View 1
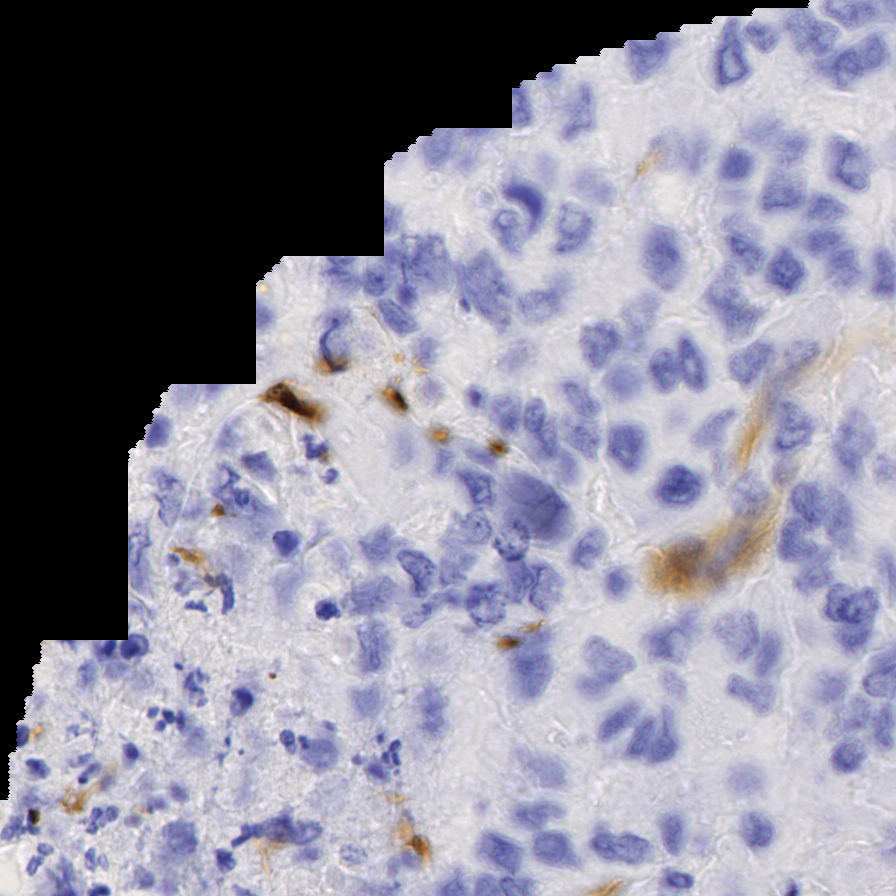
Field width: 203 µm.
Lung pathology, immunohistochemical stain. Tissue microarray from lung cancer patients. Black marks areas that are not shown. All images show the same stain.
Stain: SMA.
The field consists mainly of tumor tissue.
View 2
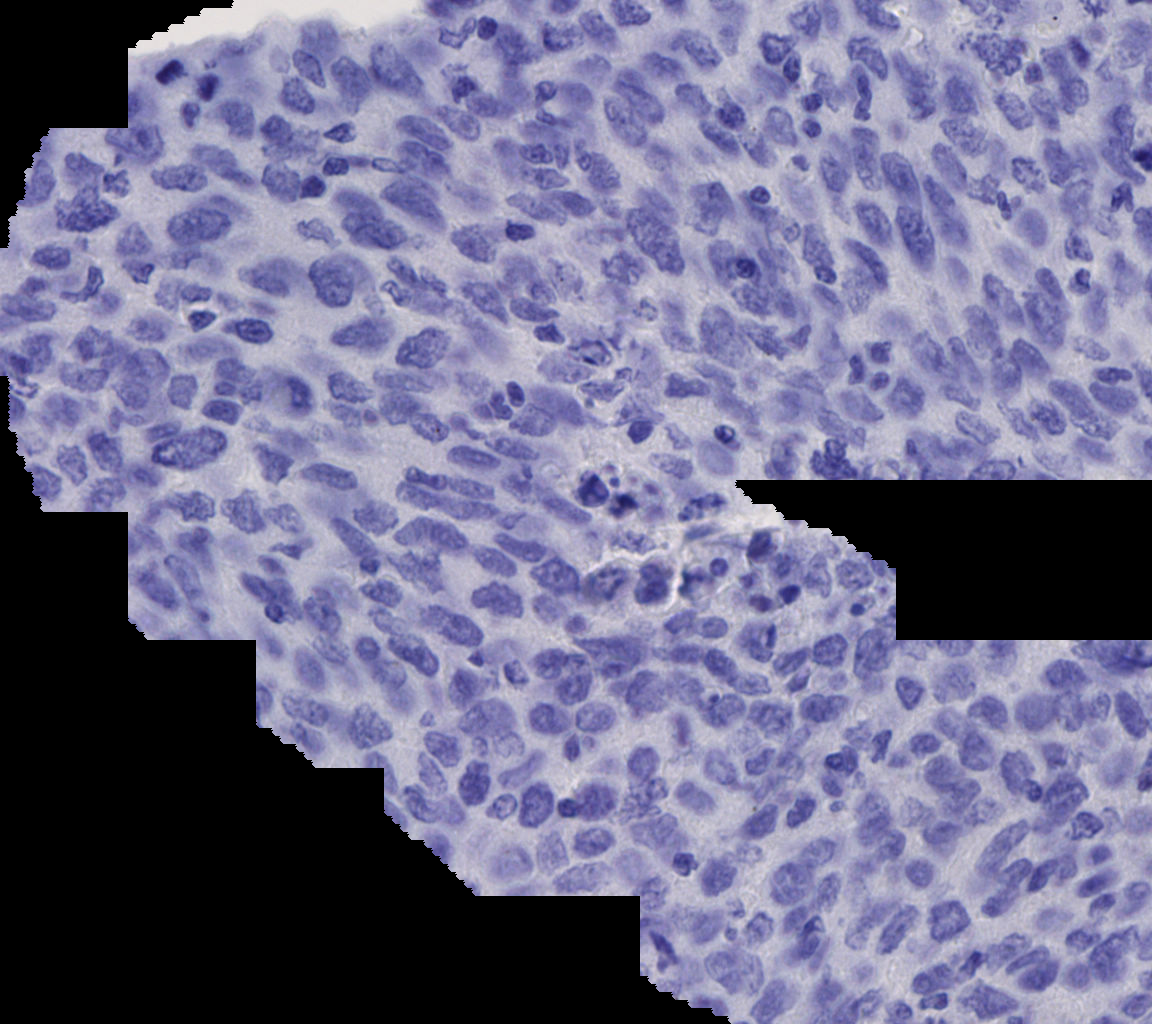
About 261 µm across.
This field shows tumor tissue.